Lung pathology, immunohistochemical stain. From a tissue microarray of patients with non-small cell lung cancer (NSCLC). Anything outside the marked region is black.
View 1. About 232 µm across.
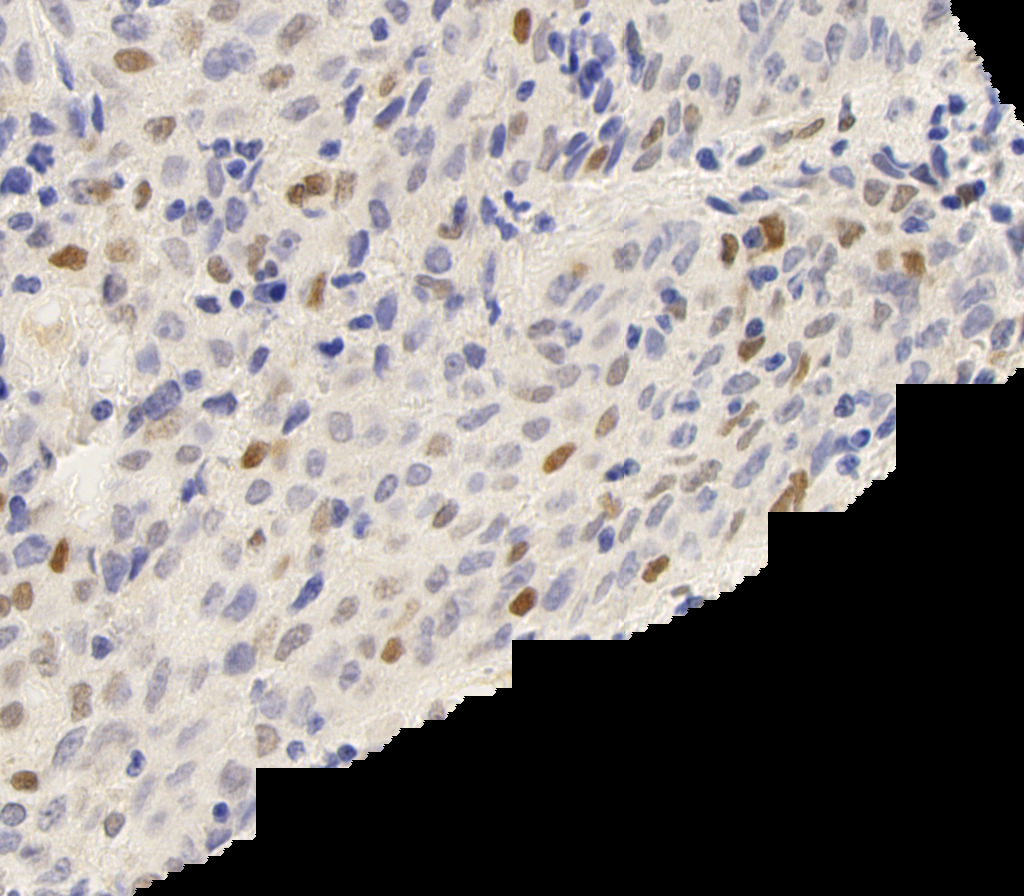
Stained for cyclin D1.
Tissue type: tumor tissue.
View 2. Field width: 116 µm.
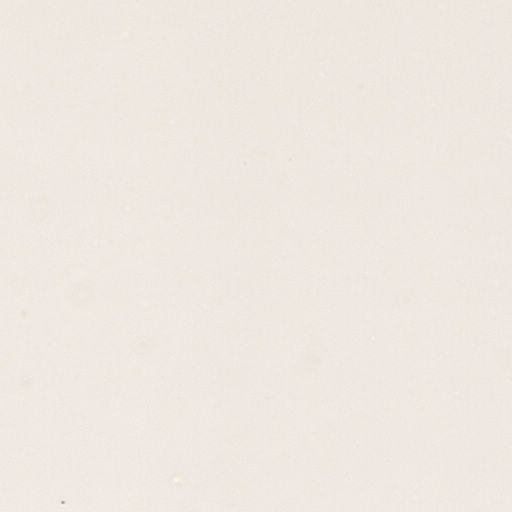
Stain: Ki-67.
Background.
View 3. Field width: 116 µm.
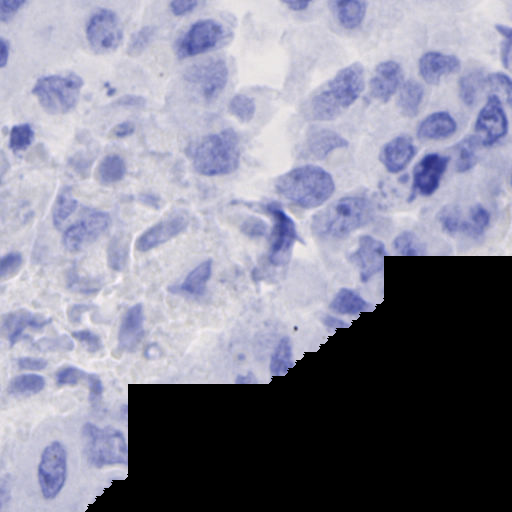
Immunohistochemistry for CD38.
The field consists mainly of tumor tissue.